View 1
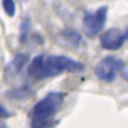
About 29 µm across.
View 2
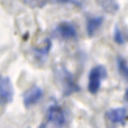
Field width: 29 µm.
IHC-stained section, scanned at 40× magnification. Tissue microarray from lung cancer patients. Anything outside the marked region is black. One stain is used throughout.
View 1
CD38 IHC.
Alveolar tissue.
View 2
The region was marked as alveolar tissue.